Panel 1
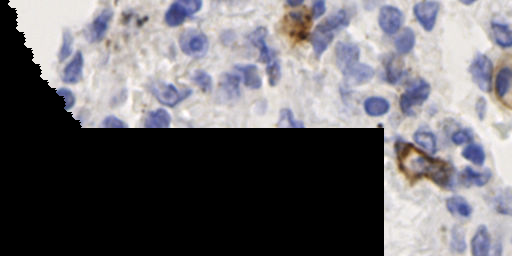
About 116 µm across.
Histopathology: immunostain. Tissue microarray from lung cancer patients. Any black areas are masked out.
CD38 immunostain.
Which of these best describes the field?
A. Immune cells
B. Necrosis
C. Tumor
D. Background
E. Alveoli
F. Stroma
E. Alveoli
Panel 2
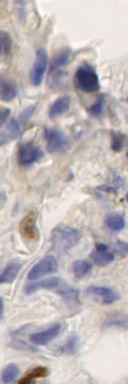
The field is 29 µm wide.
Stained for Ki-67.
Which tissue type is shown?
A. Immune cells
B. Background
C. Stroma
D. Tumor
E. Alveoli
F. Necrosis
E. Alveoli